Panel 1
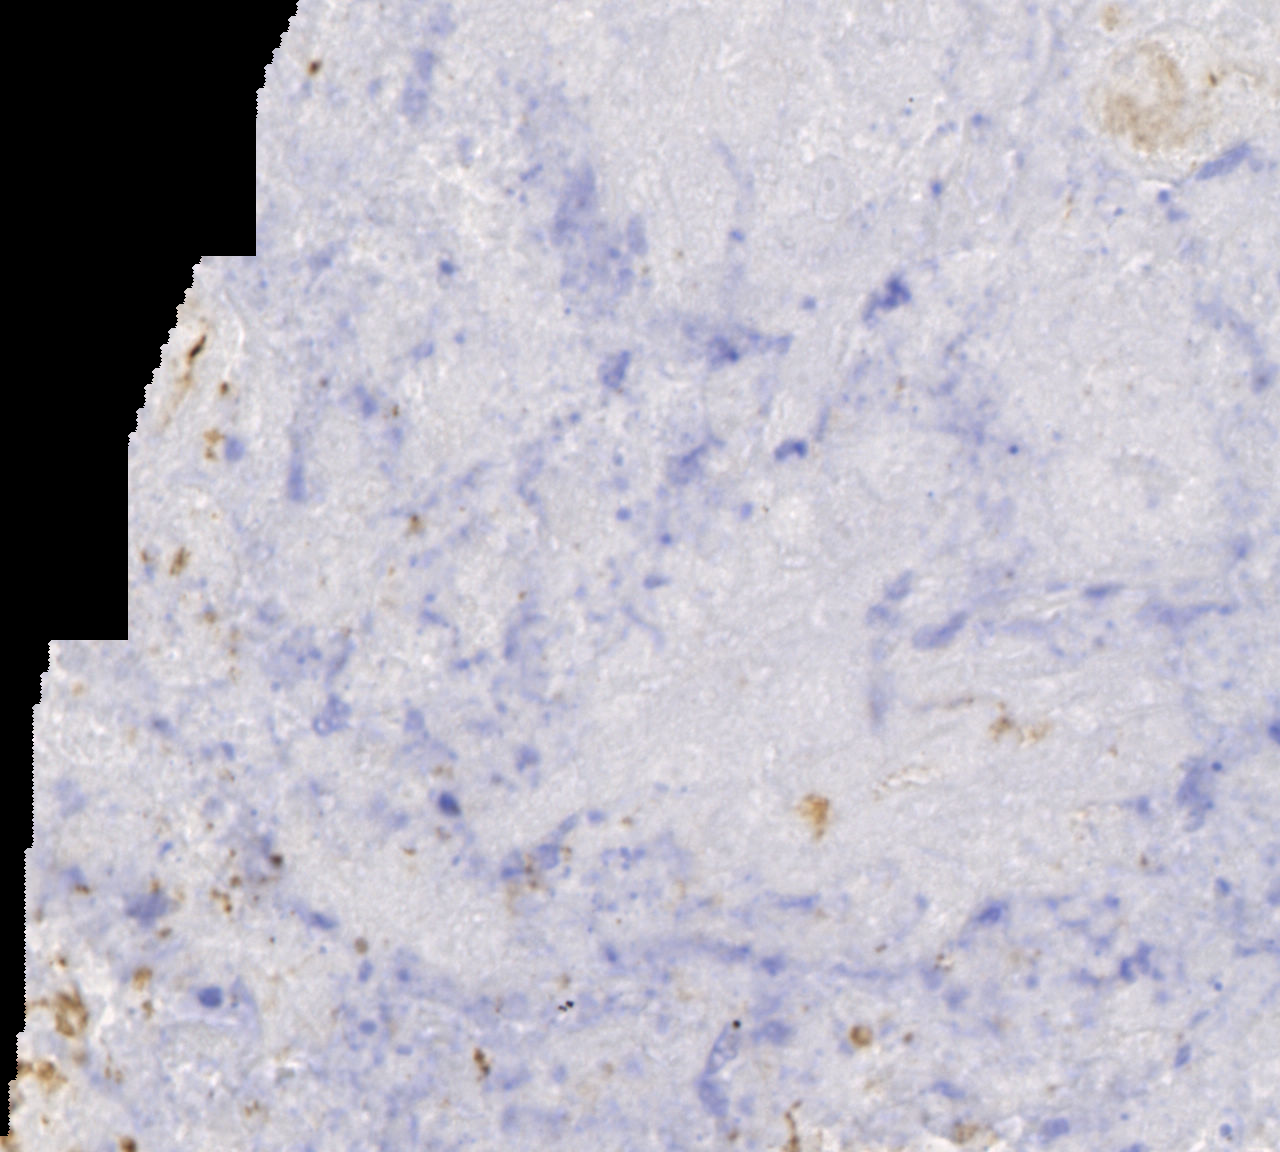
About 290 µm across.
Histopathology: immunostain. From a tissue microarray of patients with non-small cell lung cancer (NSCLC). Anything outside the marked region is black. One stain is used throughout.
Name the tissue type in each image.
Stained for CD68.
Necrotic tissue.
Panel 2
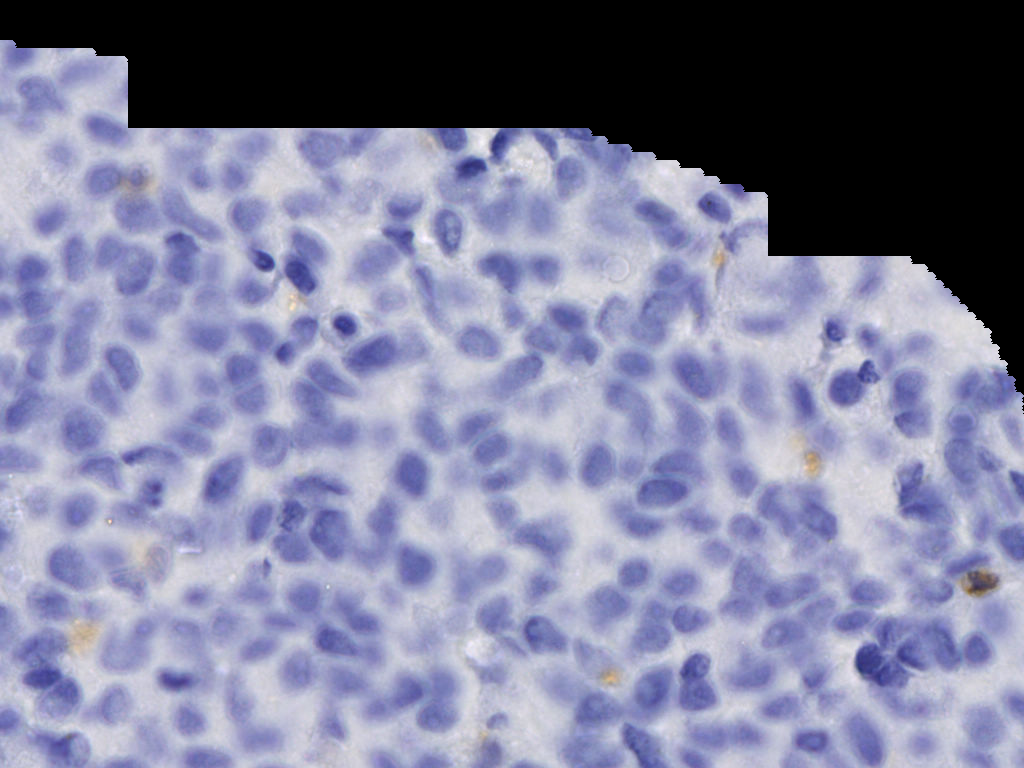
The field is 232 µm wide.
Tumor tissue.
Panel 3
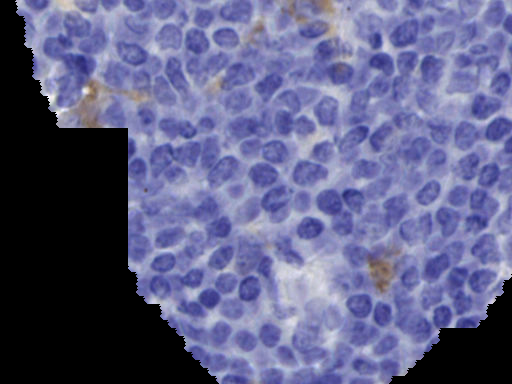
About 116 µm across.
Immune cells.